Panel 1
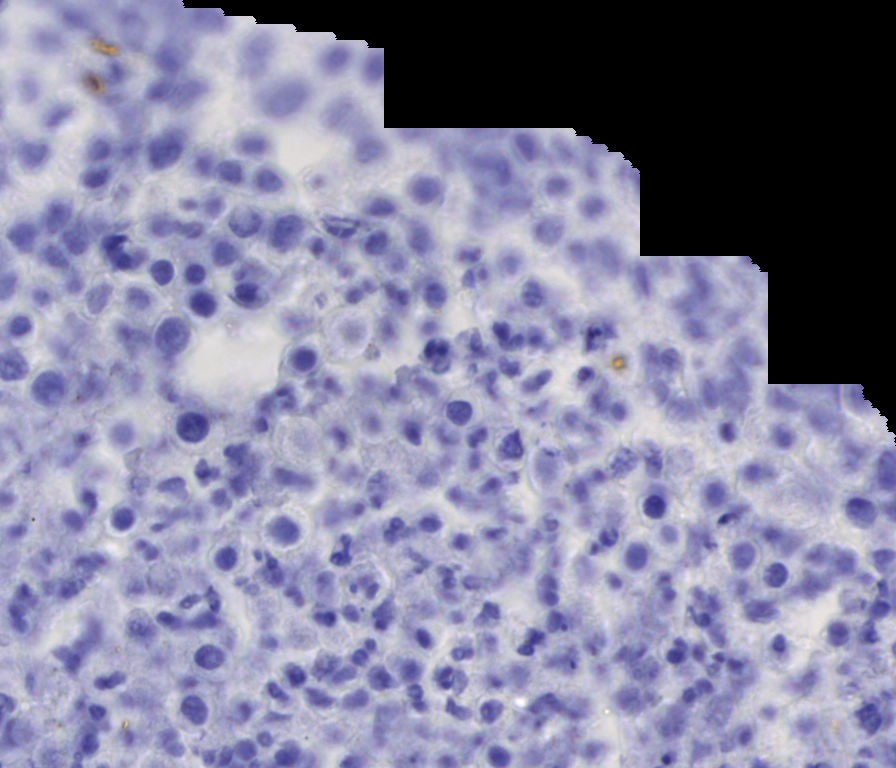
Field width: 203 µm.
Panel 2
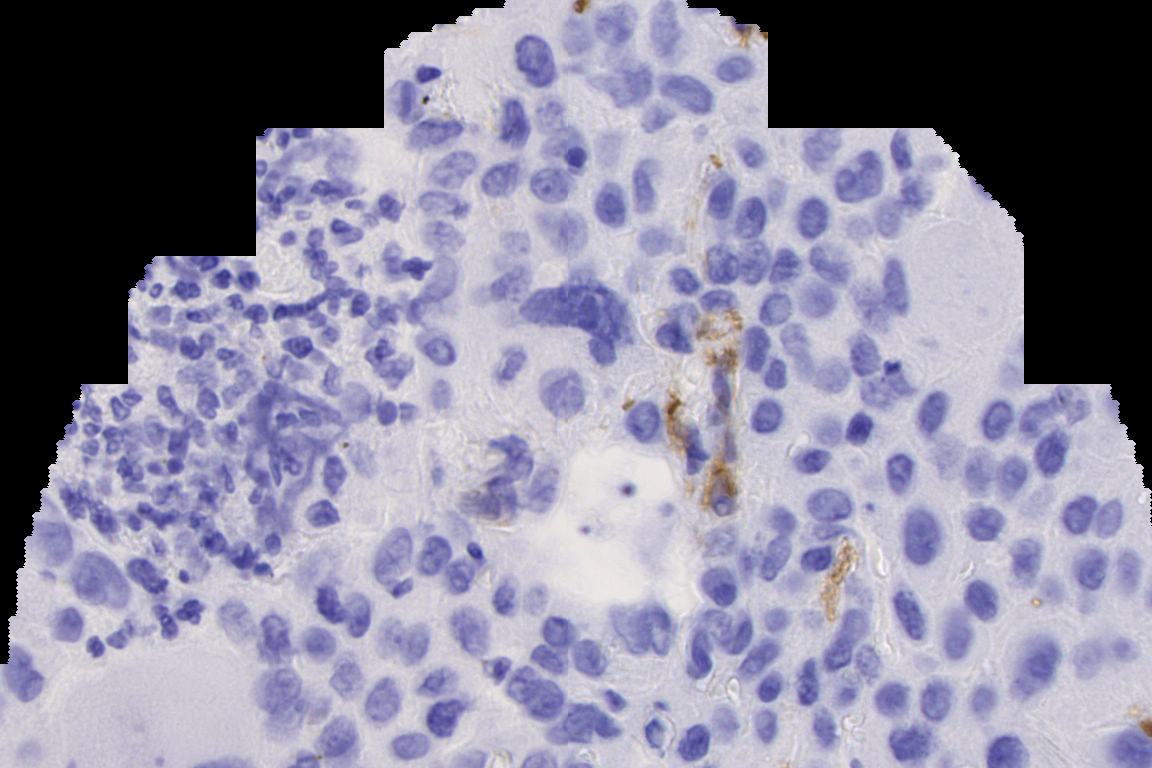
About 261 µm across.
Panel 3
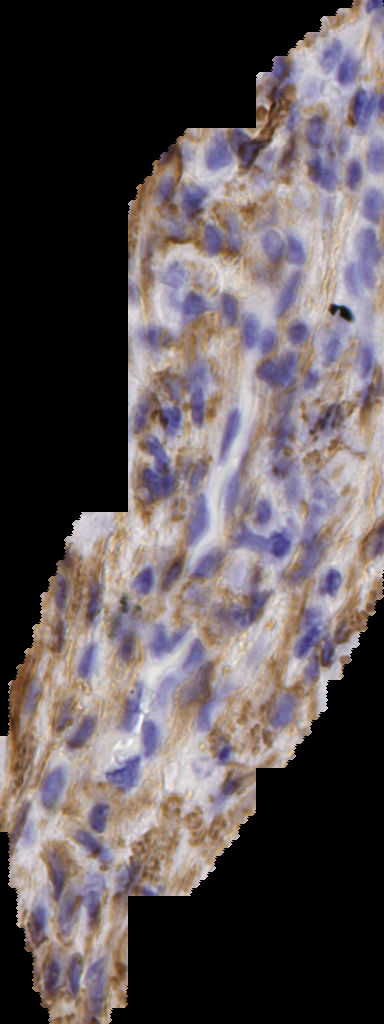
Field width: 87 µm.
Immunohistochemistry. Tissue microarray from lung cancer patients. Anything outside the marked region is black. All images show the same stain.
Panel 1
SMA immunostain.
The field consists mainly of tumor cells.
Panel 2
Tumor cells.
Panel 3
Stromal tissue.